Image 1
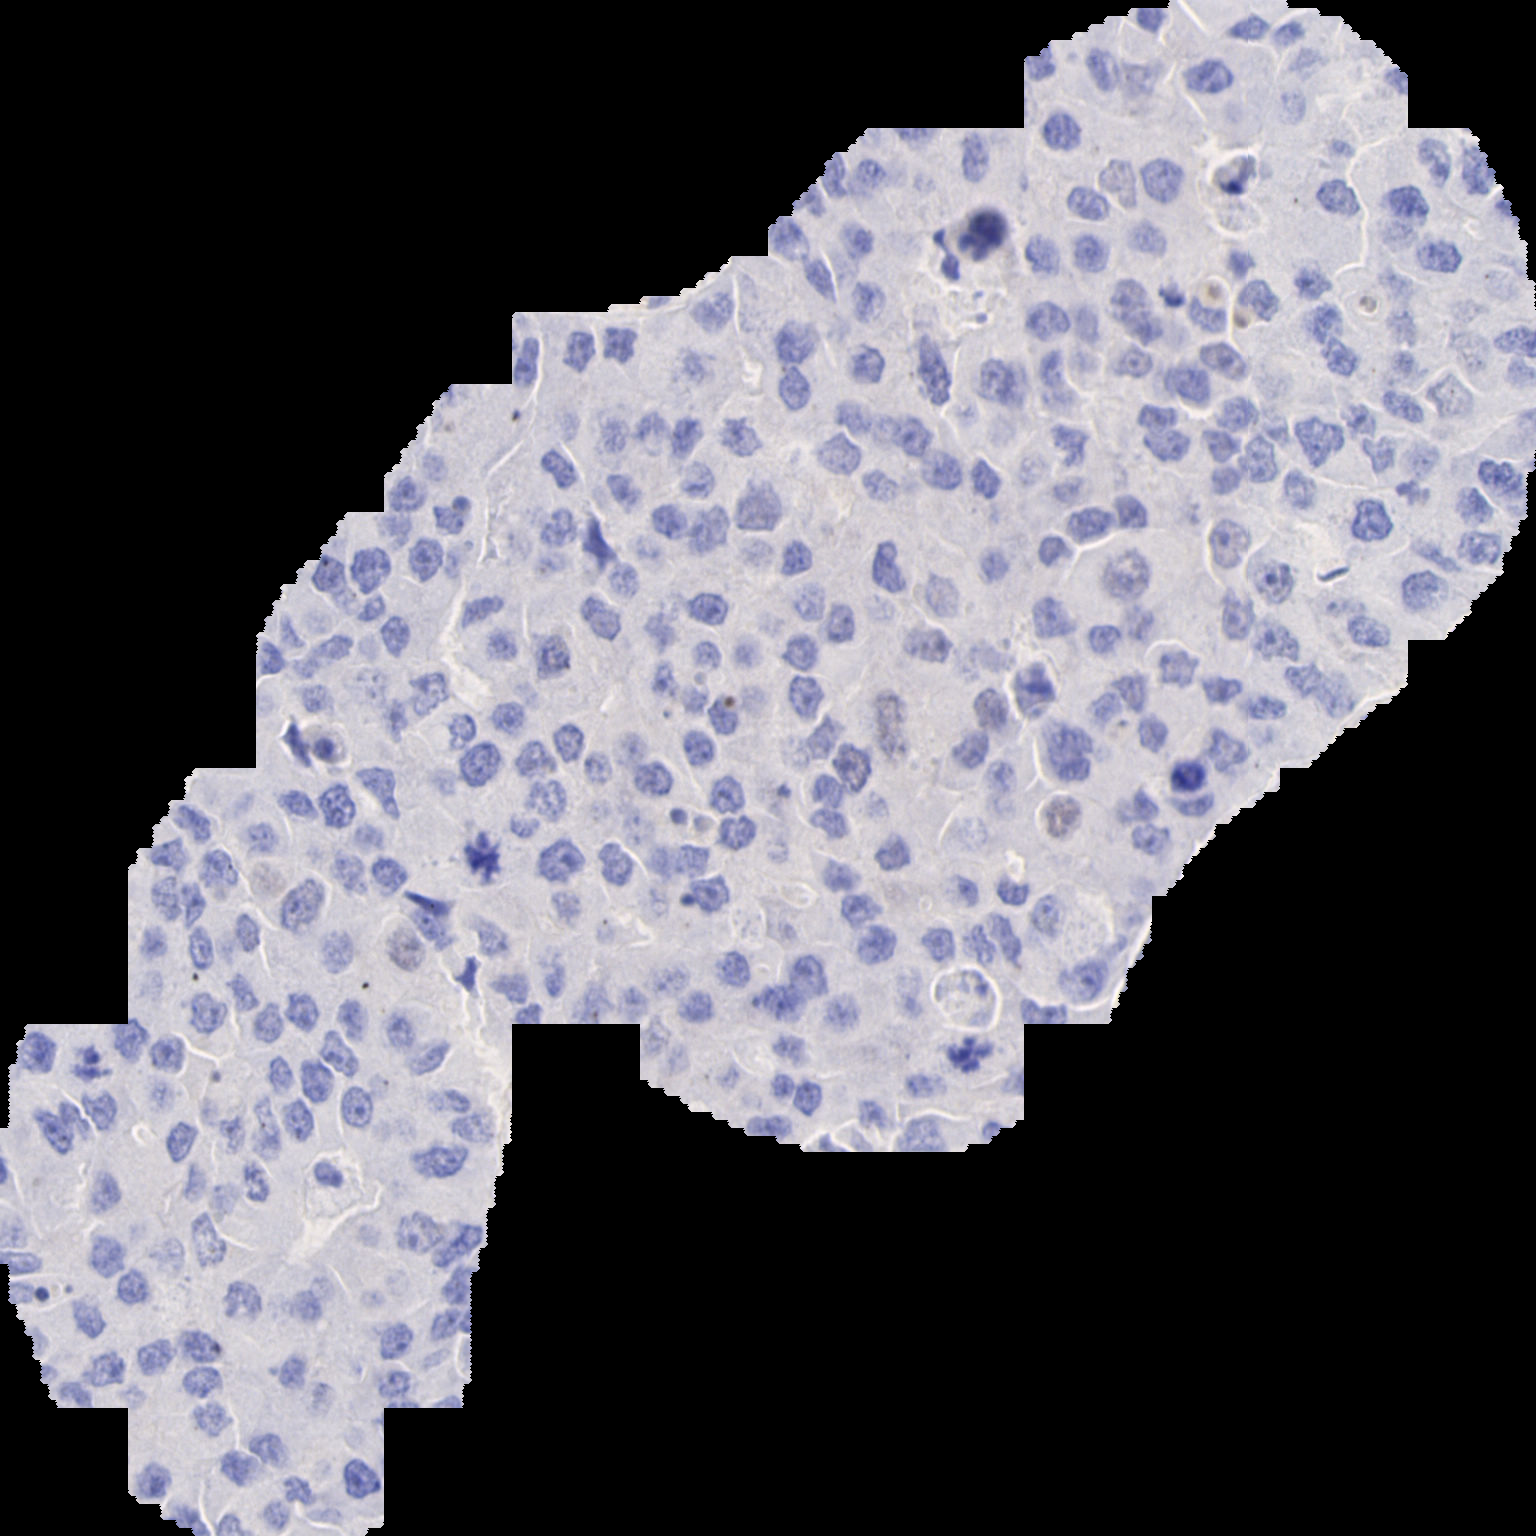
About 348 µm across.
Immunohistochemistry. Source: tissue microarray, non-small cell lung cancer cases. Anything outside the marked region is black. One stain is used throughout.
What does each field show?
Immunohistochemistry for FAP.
Tumor tissue.
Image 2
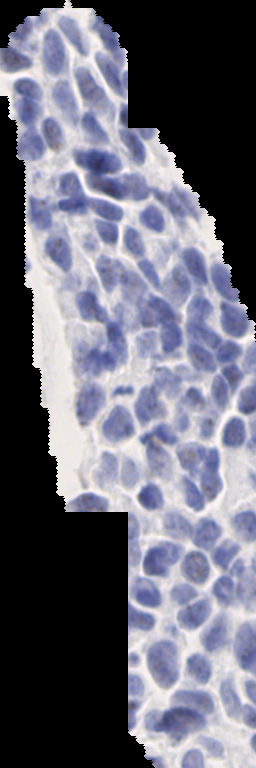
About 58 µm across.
Tumor tissue.